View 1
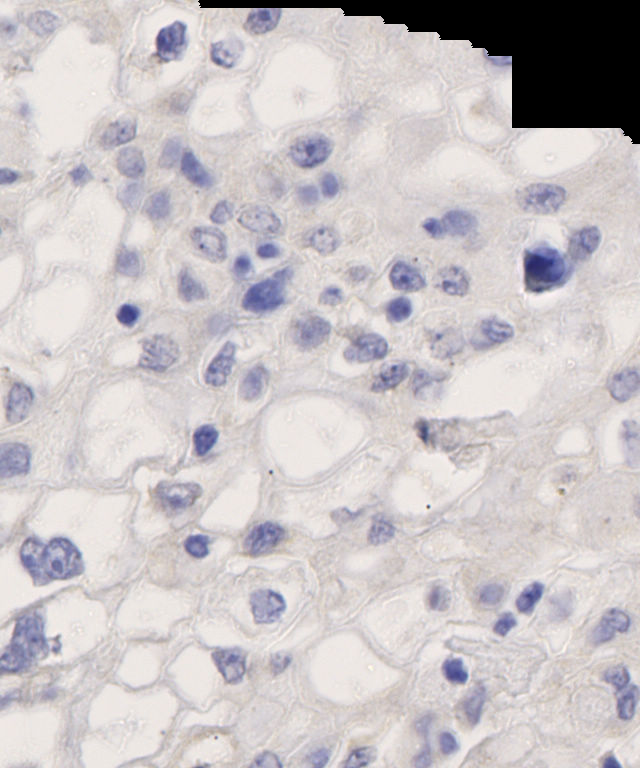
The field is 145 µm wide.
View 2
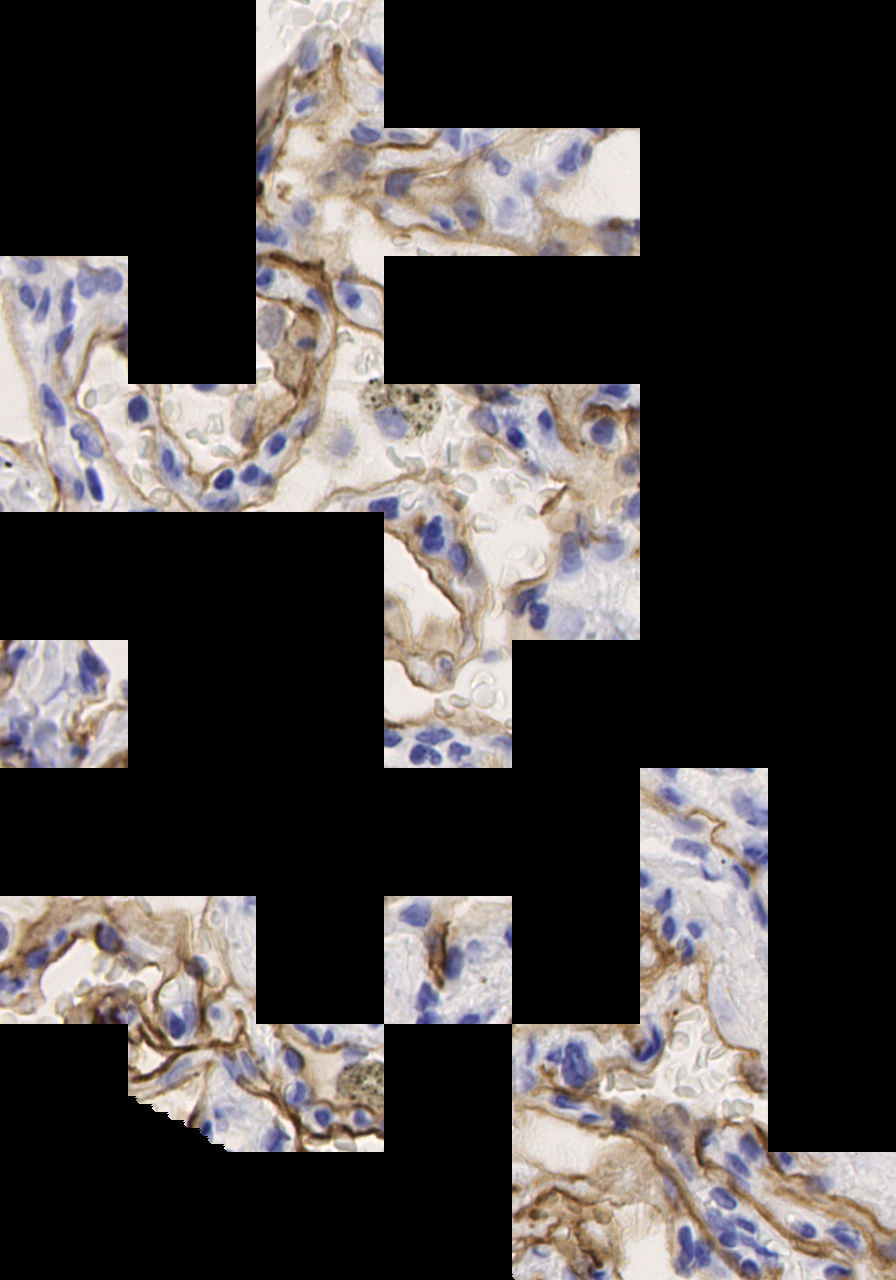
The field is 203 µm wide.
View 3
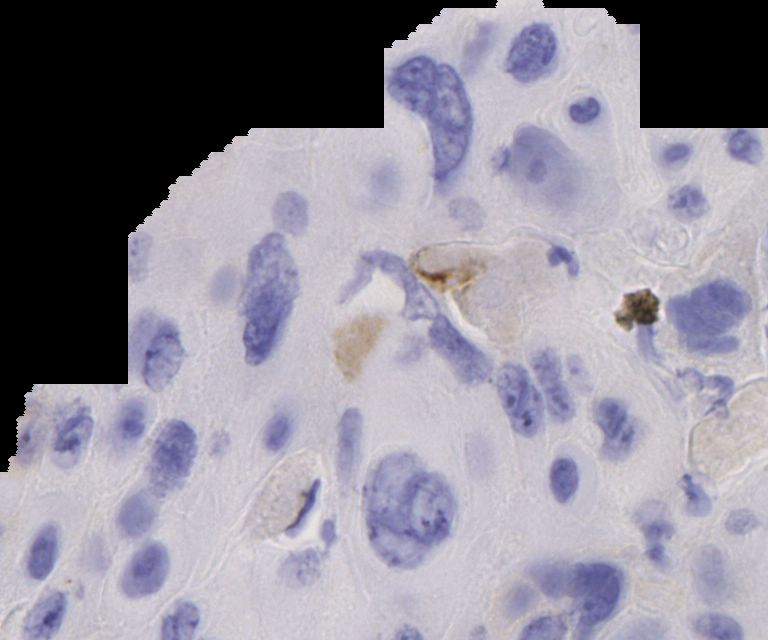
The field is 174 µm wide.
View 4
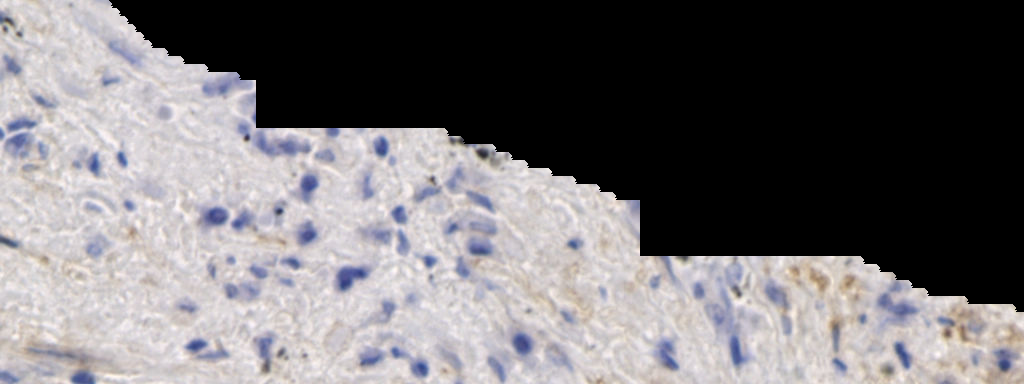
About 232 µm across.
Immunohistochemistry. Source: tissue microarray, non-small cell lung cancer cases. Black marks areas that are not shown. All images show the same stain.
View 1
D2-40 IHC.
The region was marked as tumor tissue.
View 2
Alveolar tissue.
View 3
Tumor tissue.
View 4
Predominantly stroma.